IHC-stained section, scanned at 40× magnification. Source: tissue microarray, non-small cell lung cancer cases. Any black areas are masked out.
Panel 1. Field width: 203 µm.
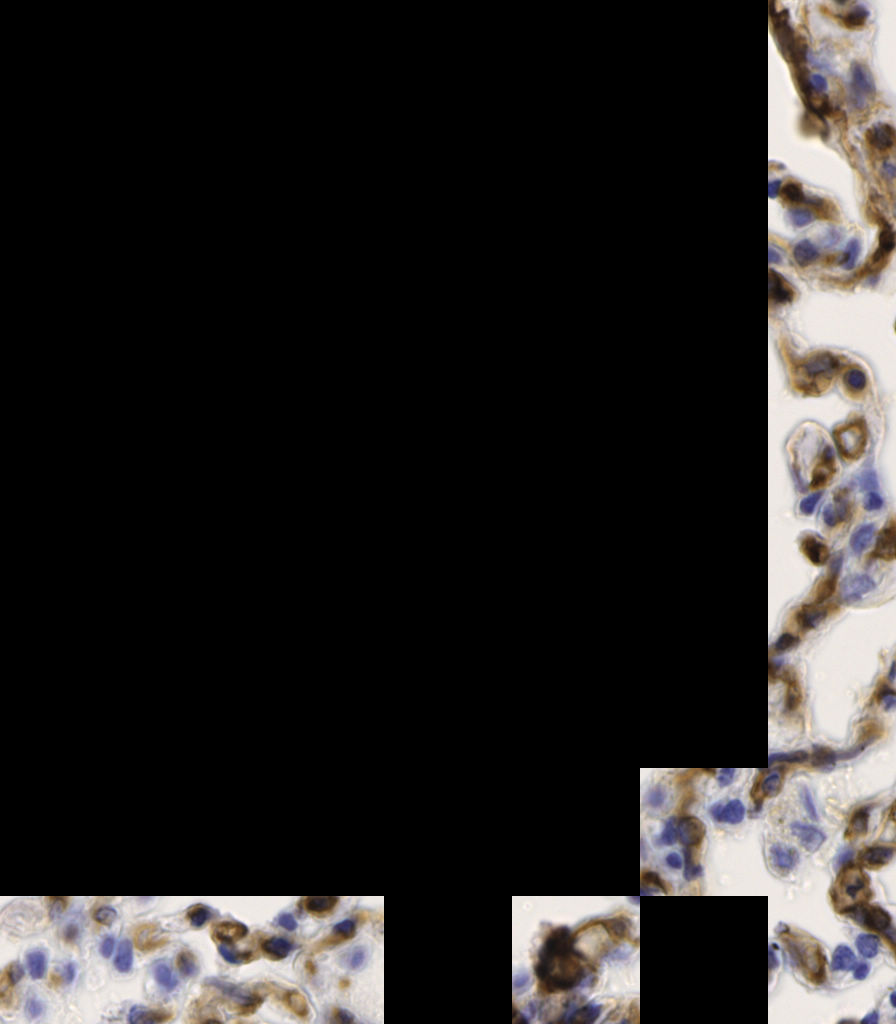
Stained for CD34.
Tissue type: alveolar tissue.
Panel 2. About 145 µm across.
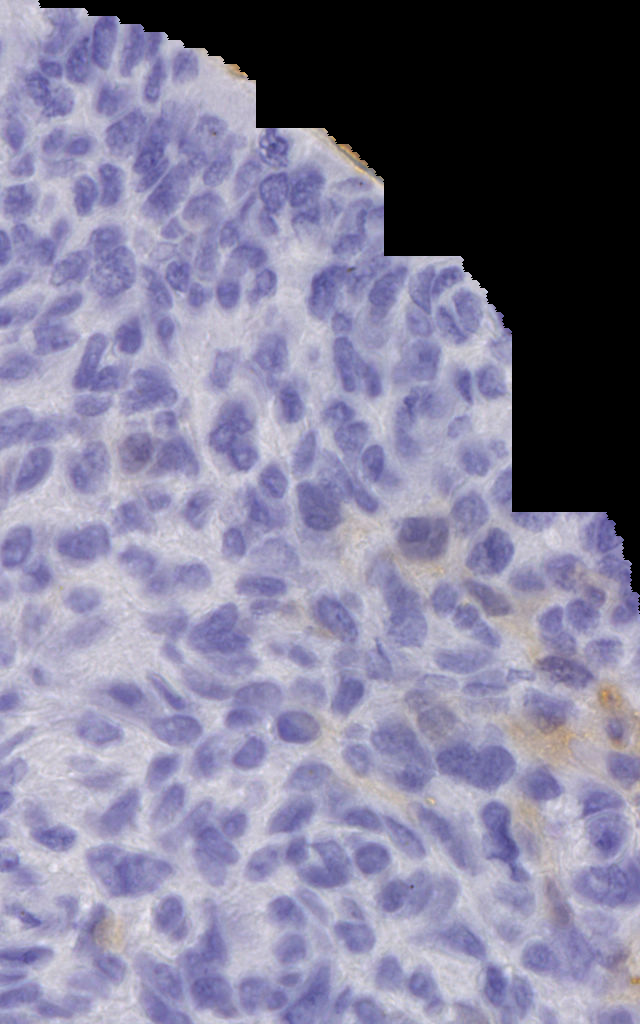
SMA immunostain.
Predominantly tumor cells.
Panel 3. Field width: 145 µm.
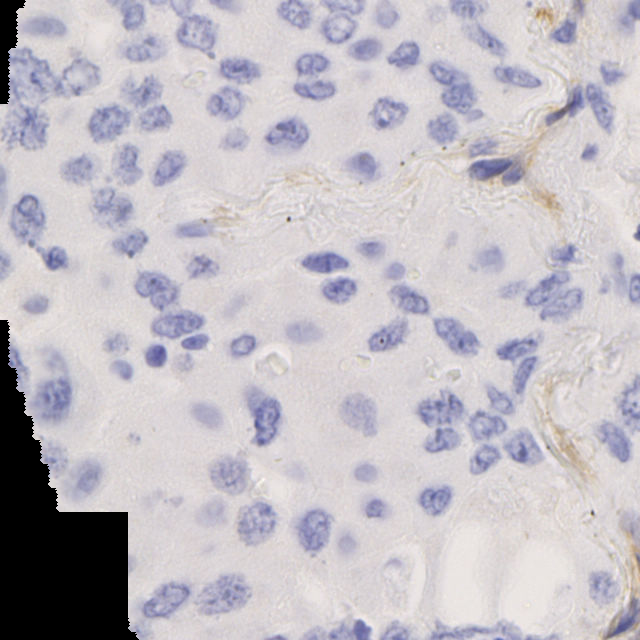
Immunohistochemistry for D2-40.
The field consists mainly of tumor cells.